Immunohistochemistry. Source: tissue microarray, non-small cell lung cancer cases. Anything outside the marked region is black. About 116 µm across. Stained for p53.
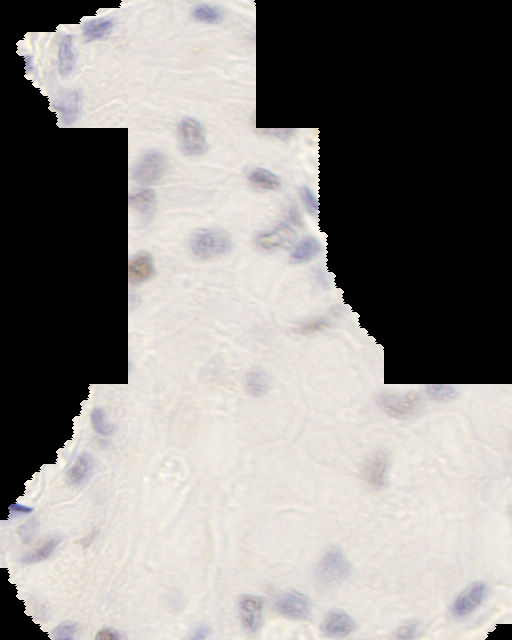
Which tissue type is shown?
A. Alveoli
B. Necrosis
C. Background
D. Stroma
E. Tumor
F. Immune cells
E. Tumor